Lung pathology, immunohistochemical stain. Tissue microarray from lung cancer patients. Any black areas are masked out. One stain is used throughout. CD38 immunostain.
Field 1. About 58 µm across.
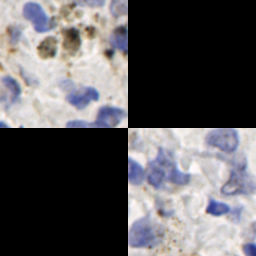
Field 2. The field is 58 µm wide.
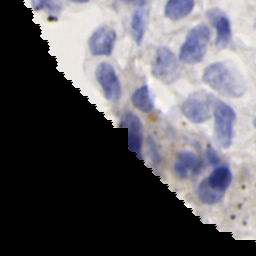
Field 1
{"tissue": "alveoli"}
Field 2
{"tissue": "alveoli"}